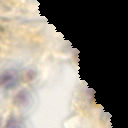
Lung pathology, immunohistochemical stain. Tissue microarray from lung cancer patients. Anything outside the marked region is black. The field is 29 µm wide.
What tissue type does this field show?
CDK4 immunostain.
Alveolar tissue.